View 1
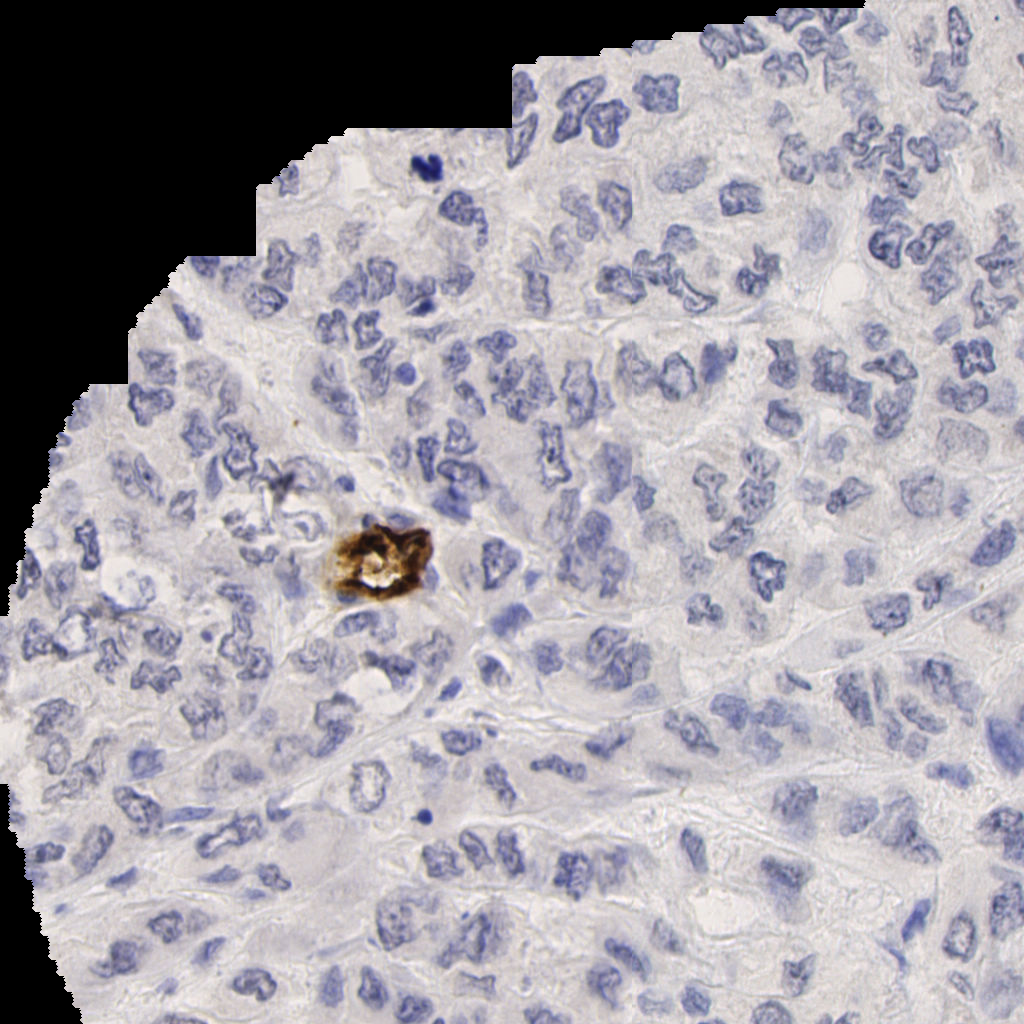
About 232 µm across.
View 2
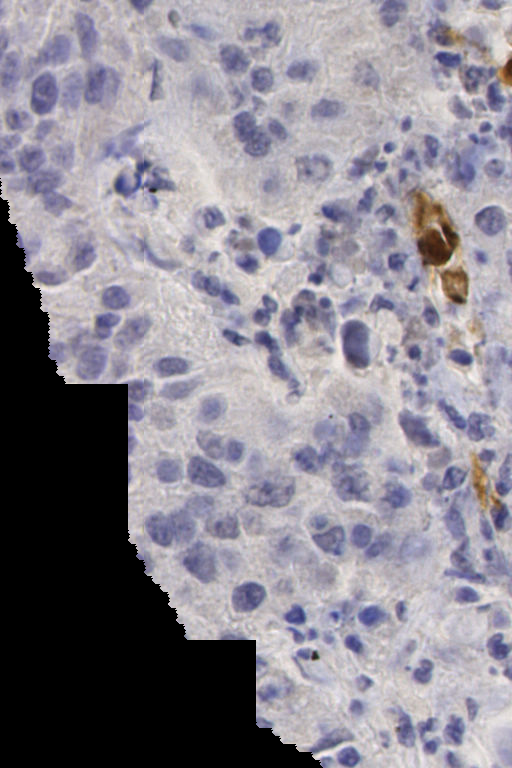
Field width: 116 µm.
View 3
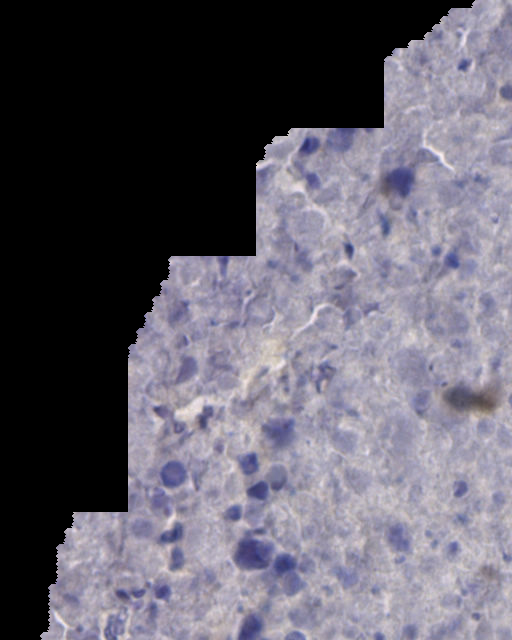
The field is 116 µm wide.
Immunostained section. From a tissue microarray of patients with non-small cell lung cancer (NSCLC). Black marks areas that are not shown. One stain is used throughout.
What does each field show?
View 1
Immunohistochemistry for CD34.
Tumor cells.
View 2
Tumor cells.
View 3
Necrosis.